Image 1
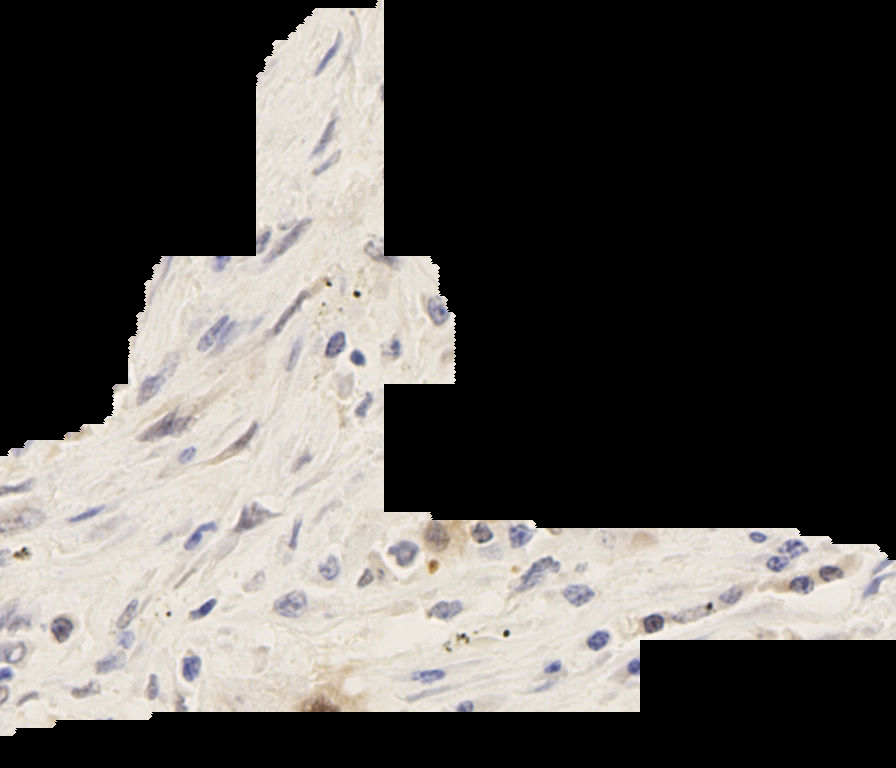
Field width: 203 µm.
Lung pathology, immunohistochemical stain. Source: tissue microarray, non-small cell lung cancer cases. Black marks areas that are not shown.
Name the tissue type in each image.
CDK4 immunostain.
Stroma.
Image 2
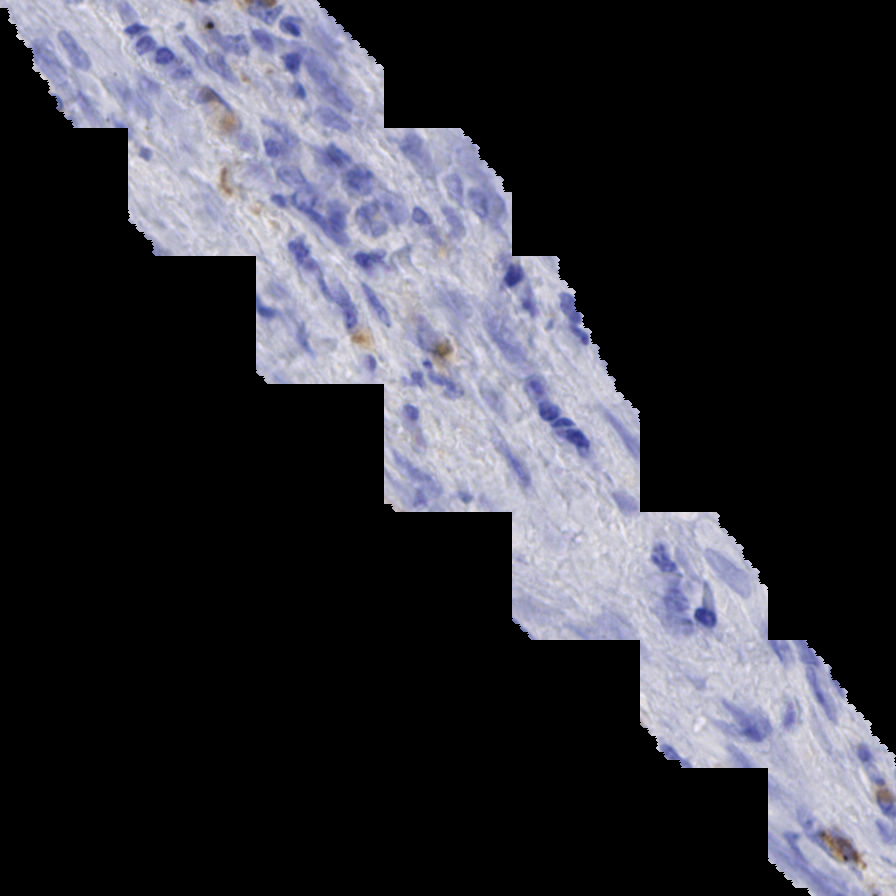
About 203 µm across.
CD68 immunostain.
Stroma.
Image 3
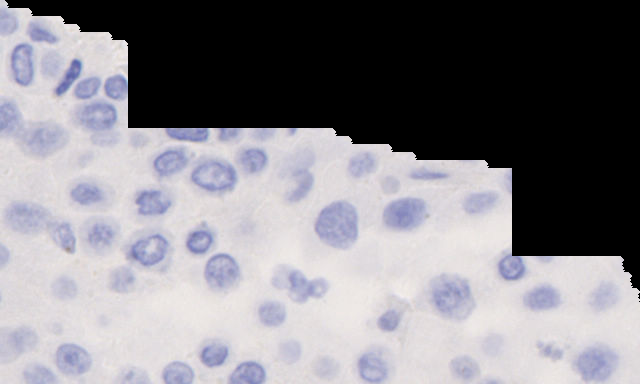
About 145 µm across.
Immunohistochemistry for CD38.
Tumor cells.
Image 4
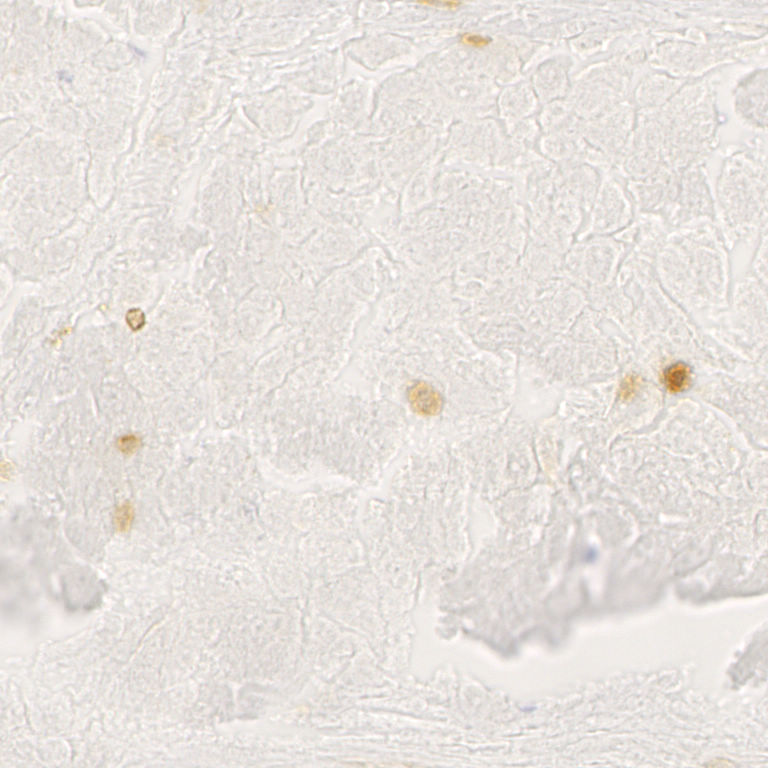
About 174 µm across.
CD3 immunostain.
Necrotic tissue.